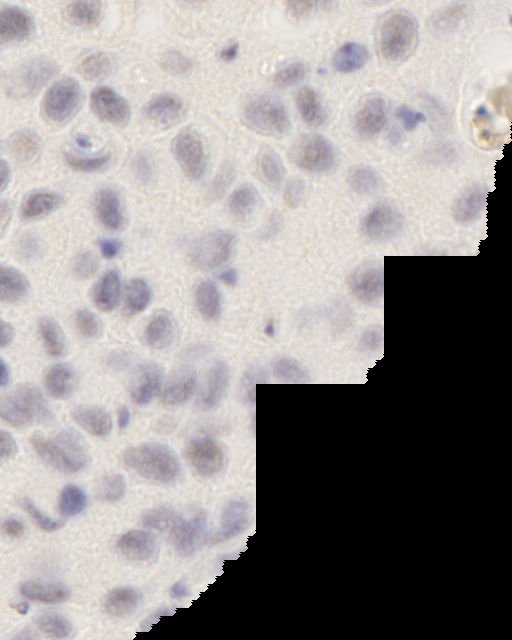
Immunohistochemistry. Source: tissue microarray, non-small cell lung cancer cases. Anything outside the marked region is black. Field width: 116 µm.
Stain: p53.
This field shows tumor.